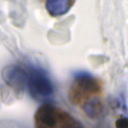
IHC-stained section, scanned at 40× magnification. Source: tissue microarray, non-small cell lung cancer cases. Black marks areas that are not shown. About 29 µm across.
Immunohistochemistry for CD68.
The field consists mainly of alveolar tissue.